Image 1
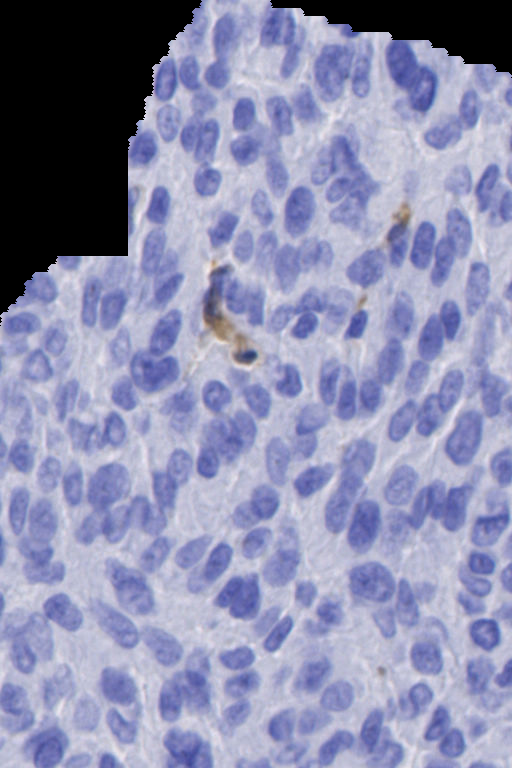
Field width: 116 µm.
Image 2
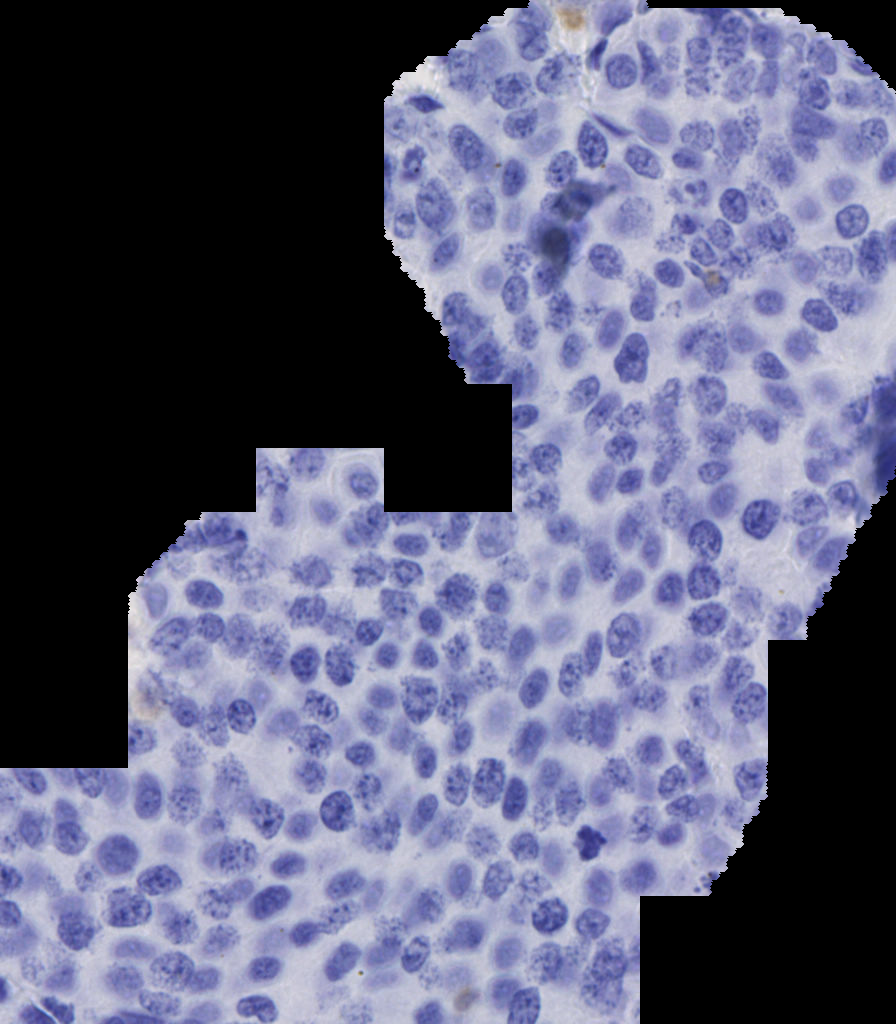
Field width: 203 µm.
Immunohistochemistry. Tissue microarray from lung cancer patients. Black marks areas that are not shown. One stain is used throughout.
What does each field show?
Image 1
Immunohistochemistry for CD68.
Tumor tissue.
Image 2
Tumor tissue.